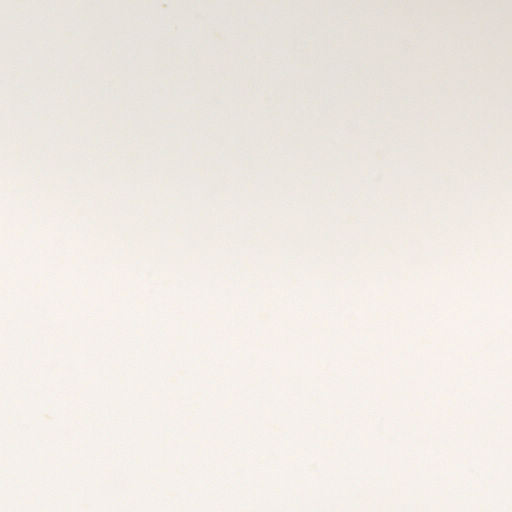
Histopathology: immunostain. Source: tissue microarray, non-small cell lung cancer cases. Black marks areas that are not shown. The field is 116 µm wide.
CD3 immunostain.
Tissue type: background.